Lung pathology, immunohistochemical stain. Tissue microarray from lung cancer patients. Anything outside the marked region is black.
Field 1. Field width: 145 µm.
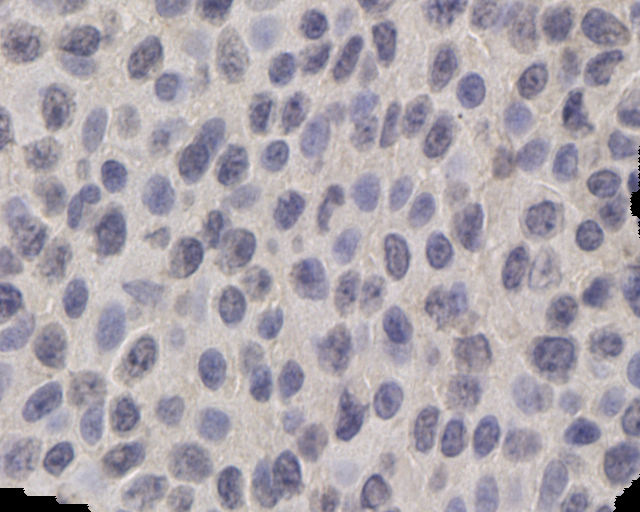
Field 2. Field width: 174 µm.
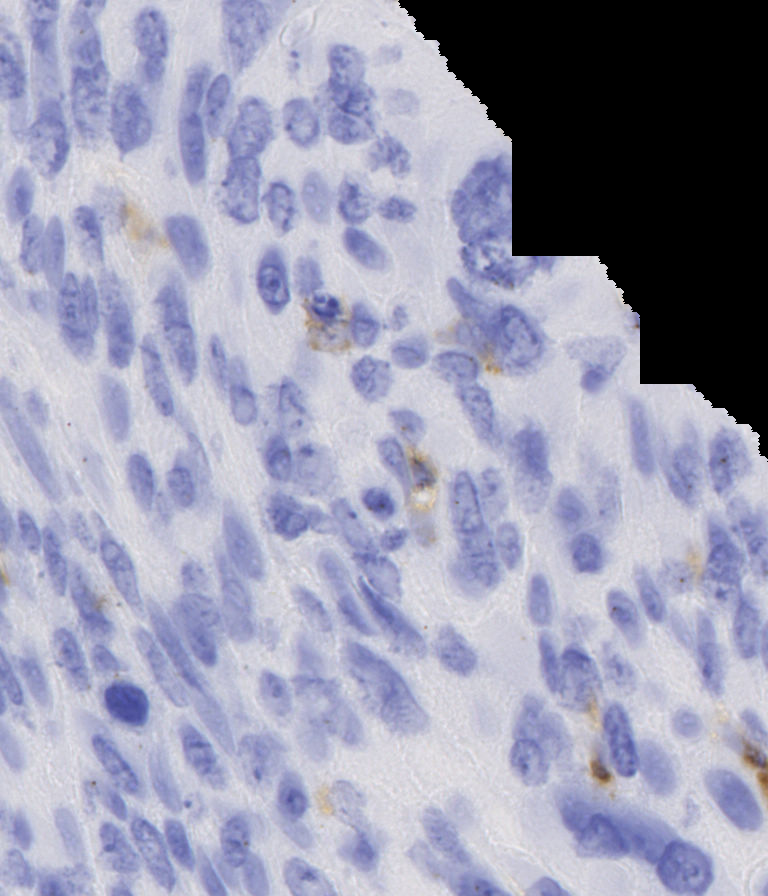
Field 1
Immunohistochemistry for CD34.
Tissue type: tumor.
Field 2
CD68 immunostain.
Predominantly tumor.